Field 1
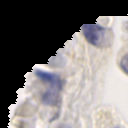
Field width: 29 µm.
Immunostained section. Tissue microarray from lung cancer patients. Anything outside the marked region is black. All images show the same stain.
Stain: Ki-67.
Tissue type: alveoli.
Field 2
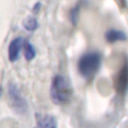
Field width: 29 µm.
This field shows alveoli.
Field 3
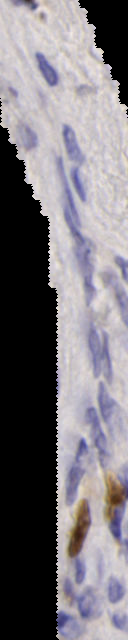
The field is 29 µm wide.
The field consists mainly of stromal tissue.
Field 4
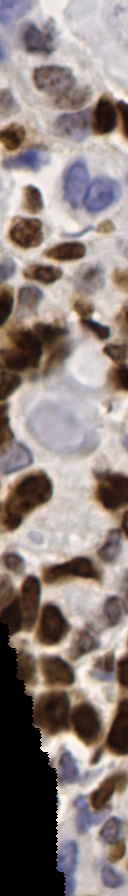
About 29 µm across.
The region was marked as tumor cells.